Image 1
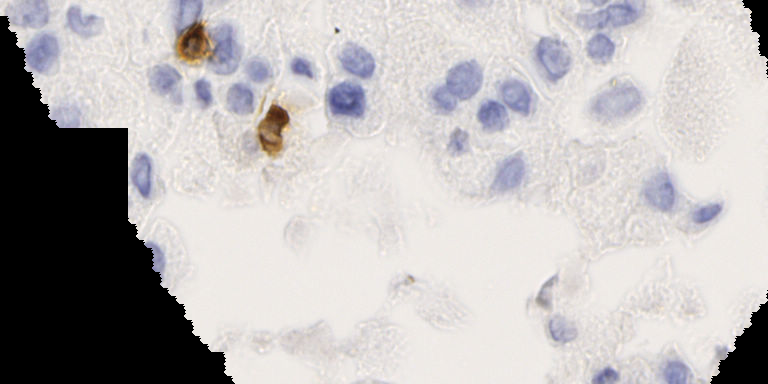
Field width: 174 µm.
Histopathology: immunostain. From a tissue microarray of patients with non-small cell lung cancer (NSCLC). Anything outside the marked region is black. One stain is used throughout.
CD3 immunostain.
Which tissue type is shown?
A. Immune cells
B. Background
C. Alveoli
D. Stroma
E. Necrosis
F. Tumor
F. Tumor
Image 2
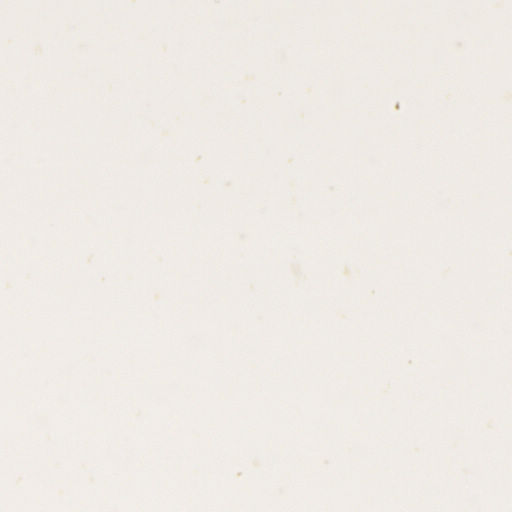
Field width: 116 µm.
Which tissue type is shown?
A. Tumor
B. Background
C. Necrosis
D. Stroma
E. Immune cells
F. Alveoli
B. Background